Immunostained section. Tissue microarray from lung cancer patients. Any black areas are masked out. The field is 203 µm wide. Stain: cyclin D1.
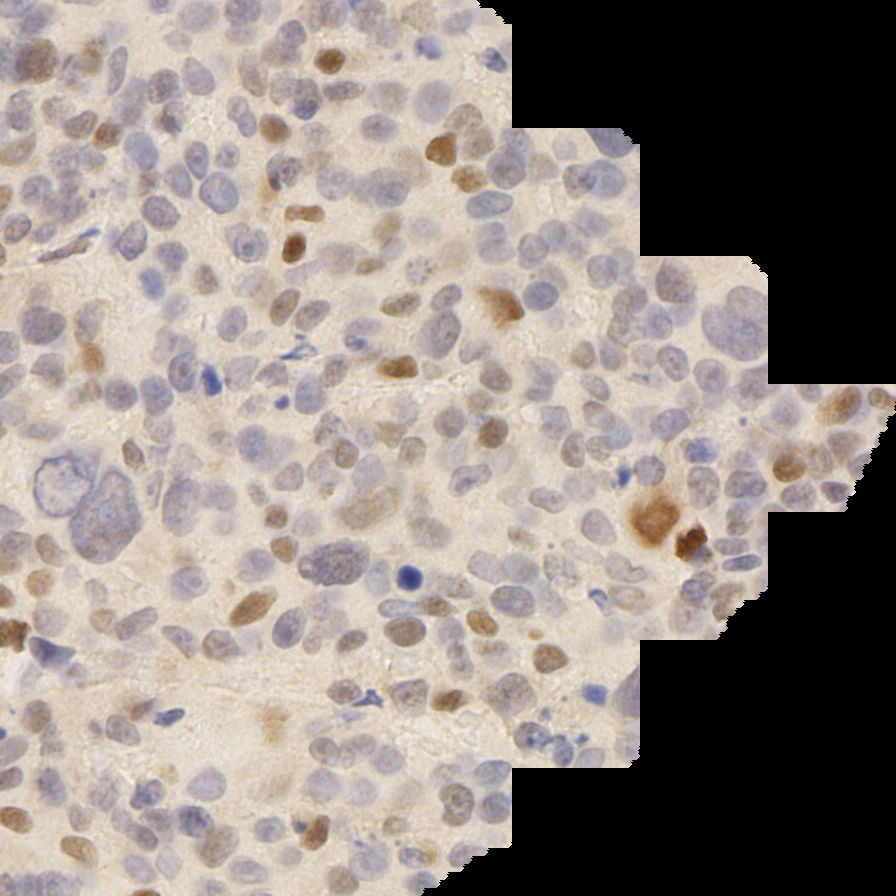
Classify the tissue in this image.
Tumor tissue.